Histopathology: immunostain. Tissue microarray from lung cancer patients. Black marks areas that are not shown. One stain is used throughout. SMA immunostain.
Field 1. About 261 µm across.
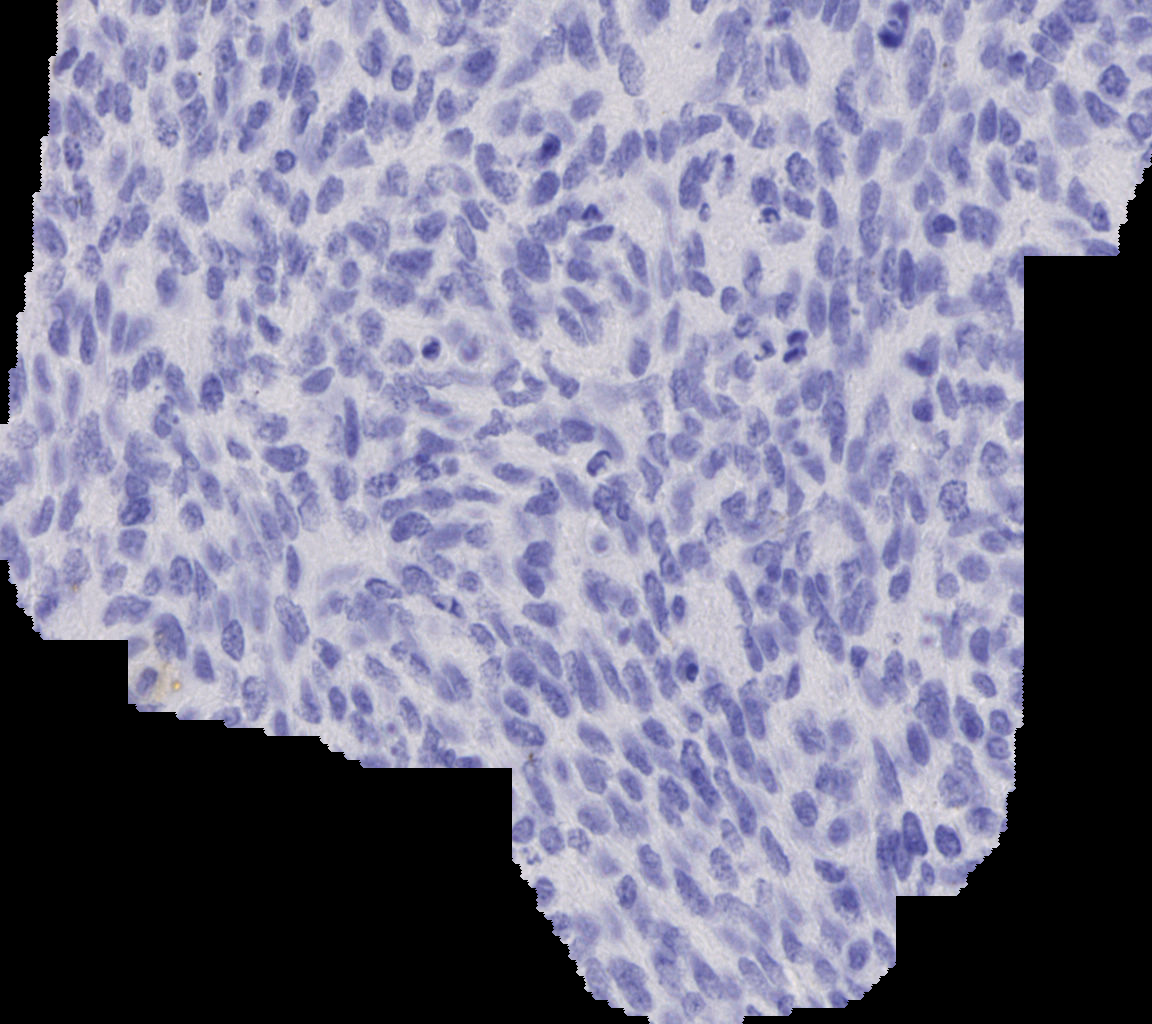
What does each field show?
Tumor tissue.
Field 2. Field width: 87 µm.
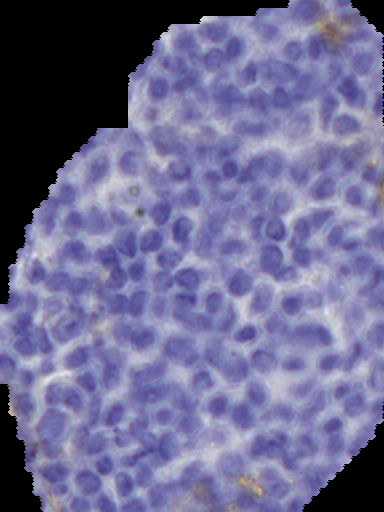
Immune cells.
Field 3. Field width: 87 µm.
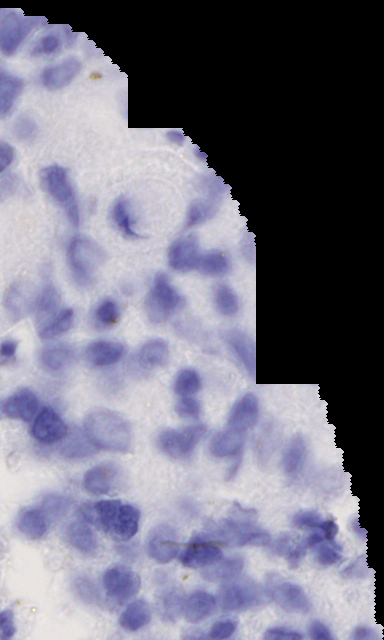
Tumor tissue.